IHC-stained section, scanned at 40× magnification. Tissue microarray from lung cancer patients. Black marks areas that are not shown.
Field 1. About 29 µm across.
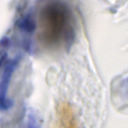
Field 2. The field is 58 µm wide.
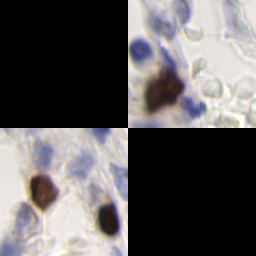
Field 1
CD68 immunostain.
This field shows alveolar tissue.
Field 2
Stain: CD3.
Predominantly alveolar tissue.